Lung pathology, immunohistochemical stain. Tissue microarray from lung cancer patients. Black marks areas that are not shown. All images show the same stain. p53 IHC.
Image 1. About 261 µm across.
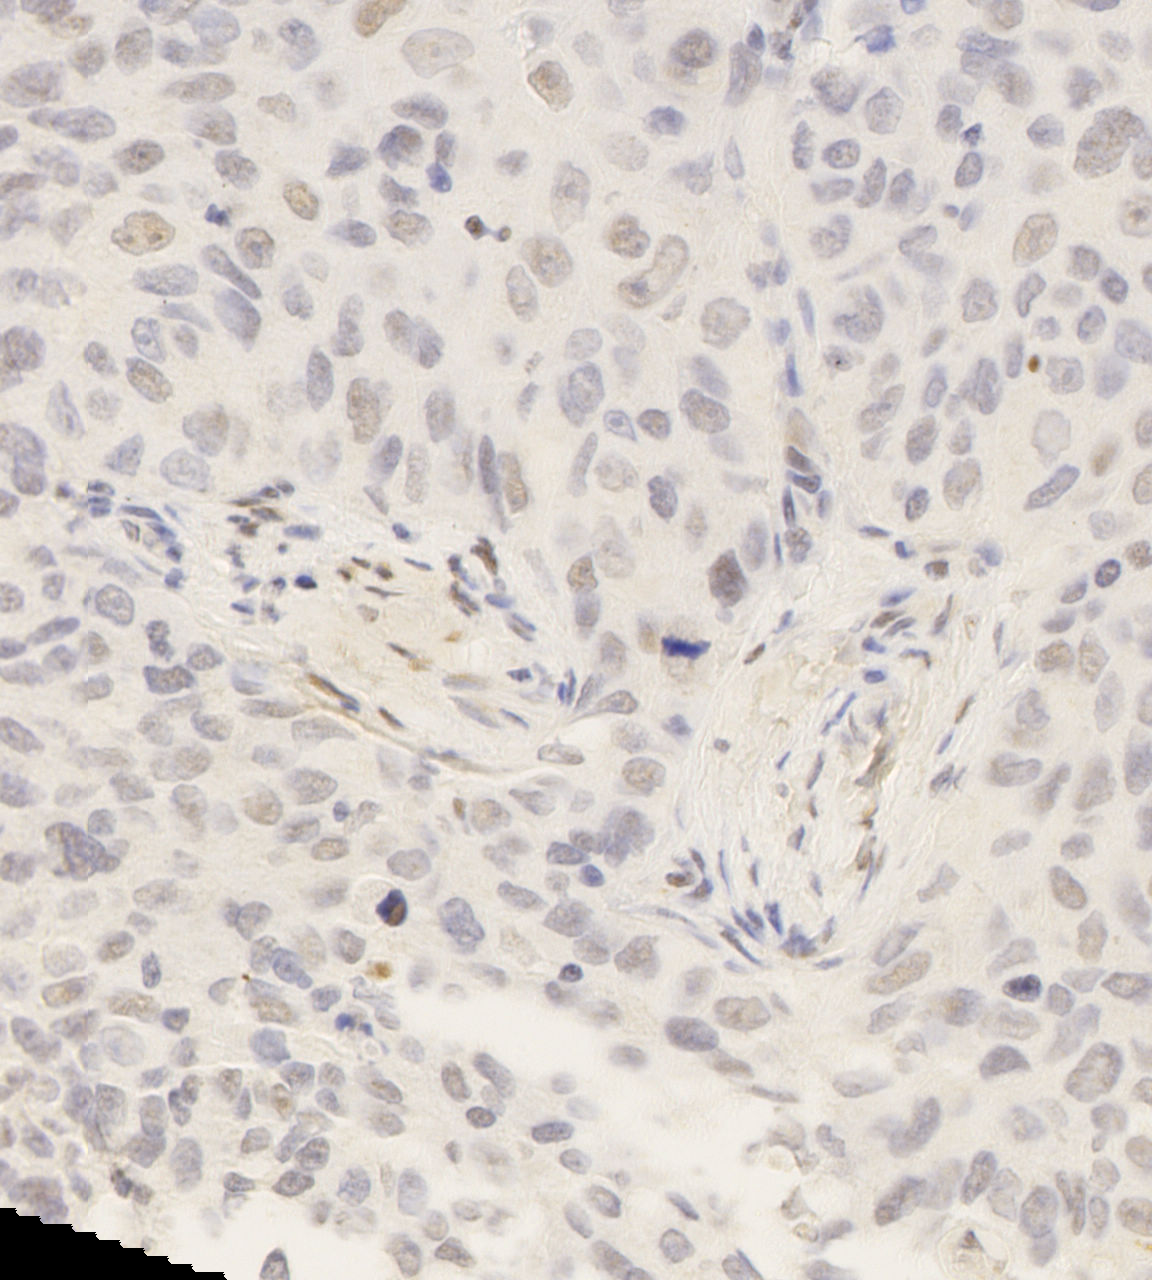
{"tissue": "tumor"}
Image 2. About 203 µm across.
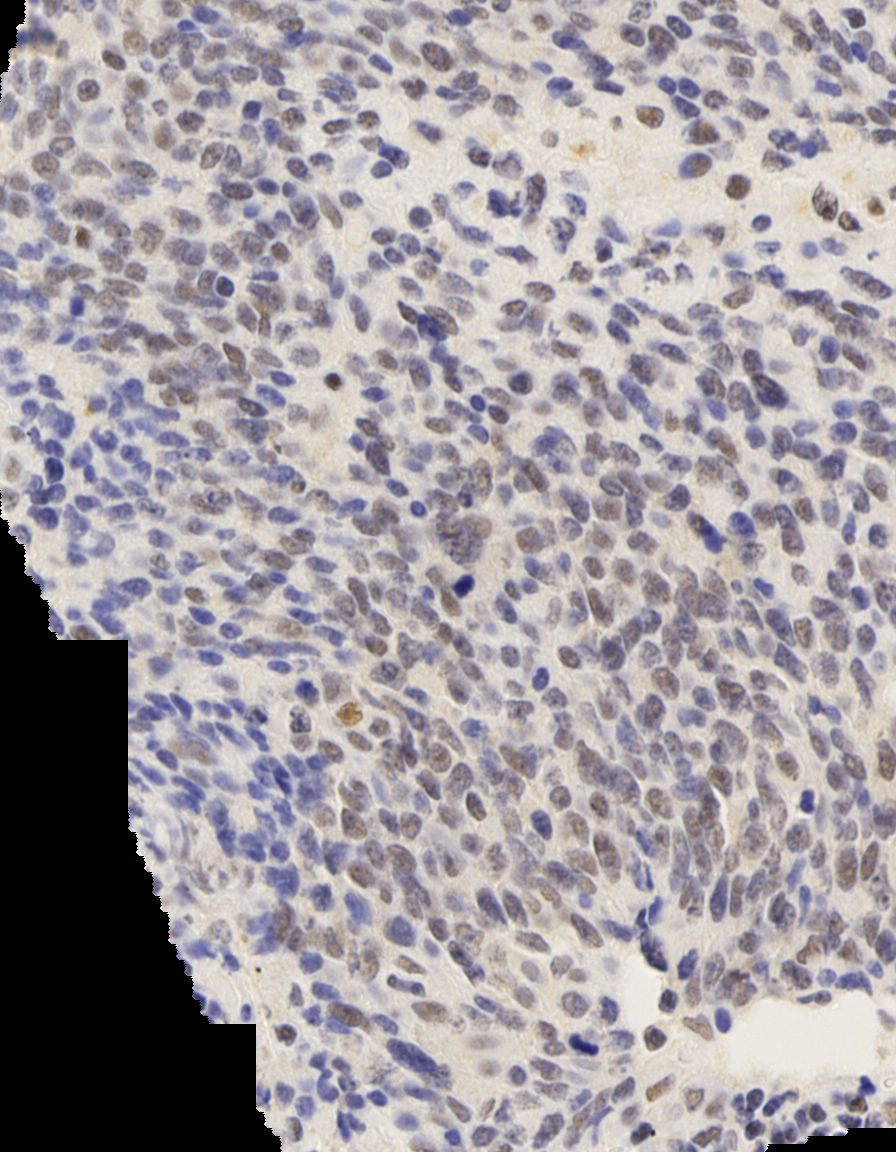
{"tissue": "tumor"}